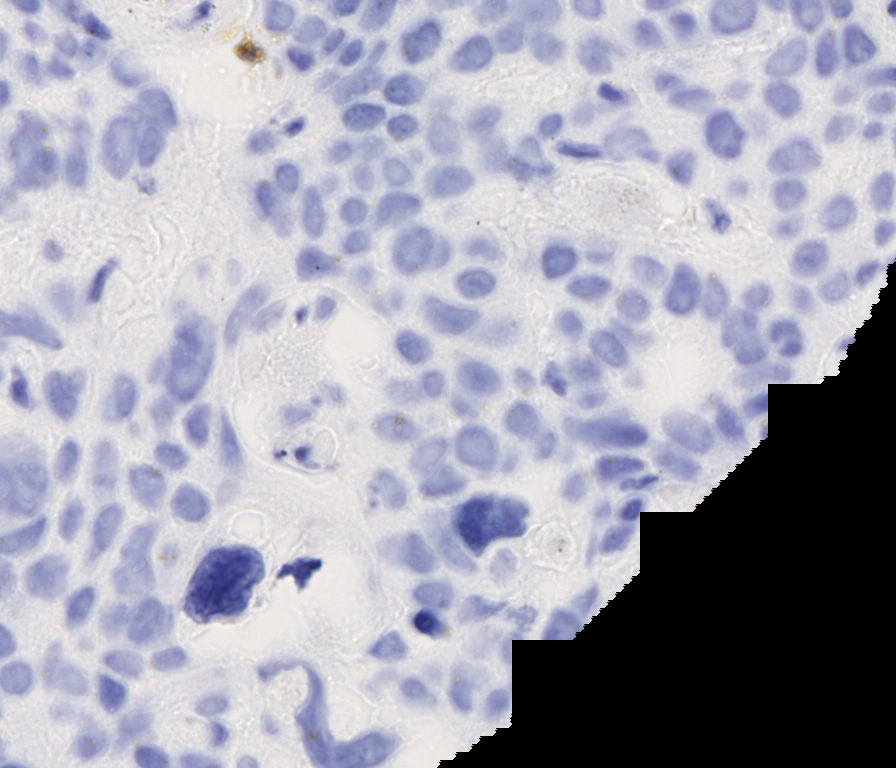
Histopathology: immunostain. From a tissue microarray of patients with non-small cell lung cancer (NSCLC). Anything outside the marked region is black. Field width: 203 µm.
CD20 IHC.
The field consists mainly of tumor cells.